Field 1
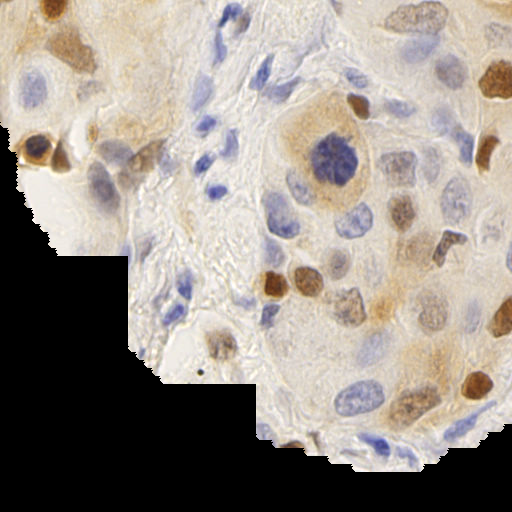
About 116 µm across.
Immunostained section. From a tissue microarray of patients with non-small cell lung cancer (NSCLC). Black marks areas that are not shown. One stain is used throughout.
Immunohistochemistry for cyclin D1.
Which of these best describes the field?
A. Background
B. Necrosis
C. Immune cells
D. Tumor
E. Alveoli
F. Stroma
D. Tumor
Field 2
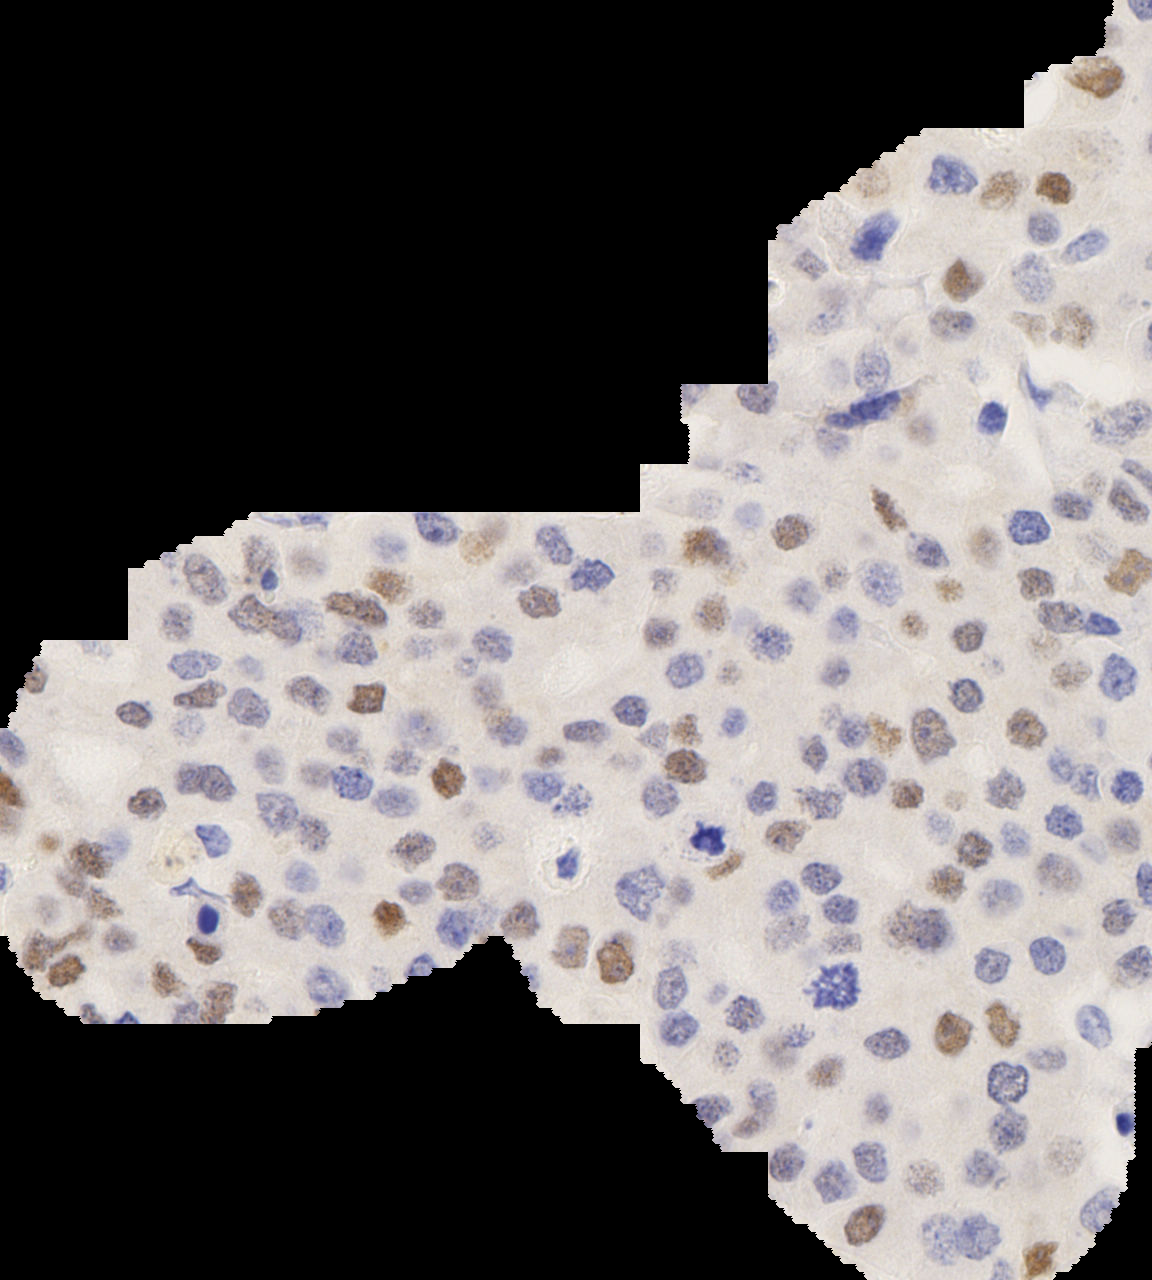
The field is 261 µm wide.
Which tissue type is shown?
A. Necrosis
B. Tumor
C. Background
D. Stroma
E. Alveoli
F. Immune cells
B. Tumor